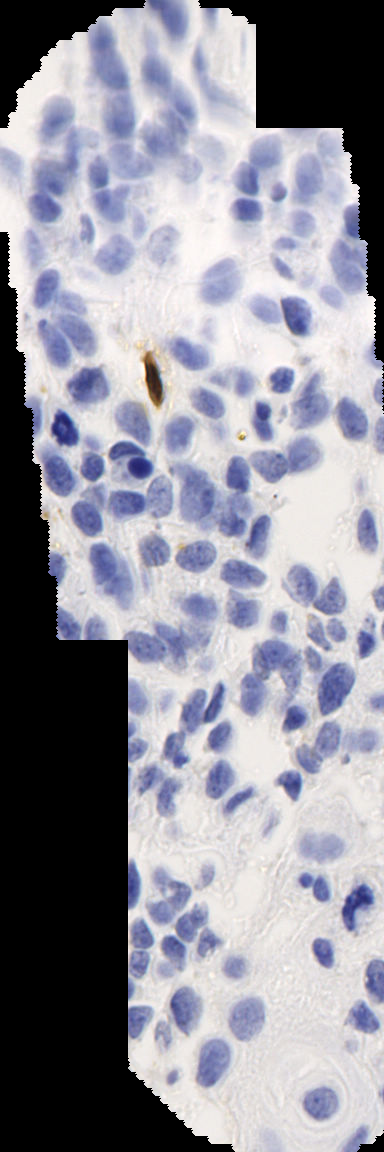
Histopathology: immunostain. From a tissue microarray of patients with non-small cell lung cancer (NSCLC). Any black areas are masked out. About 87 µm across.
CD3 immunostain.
This field shows tumor cells.